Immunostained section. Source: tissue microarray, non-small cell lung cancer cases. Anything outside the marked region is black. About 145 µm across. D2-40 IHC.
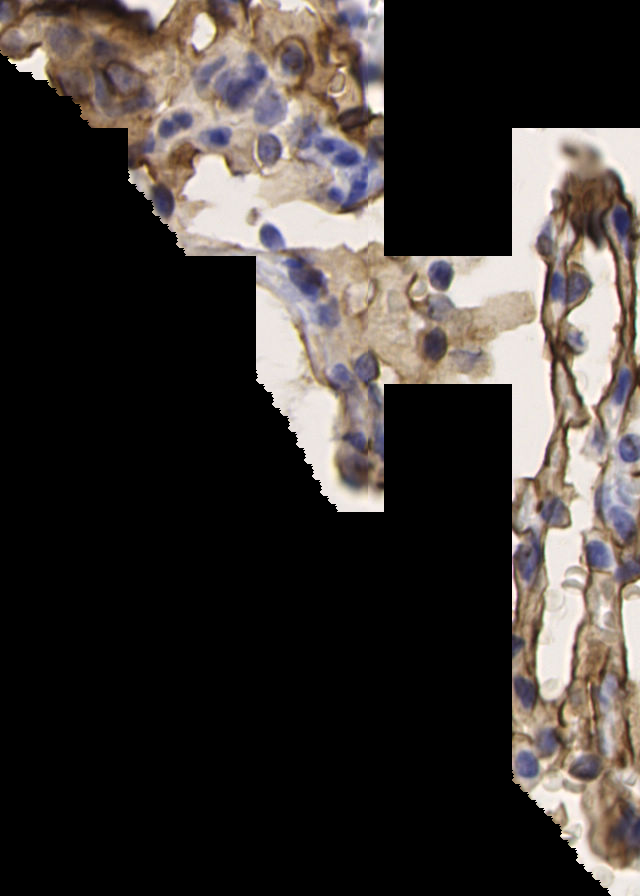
{"tissue": "alveoli"}